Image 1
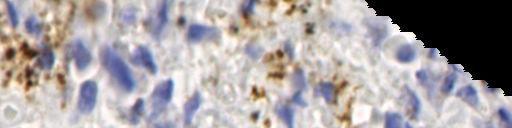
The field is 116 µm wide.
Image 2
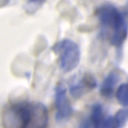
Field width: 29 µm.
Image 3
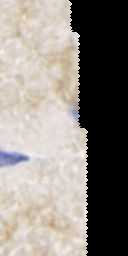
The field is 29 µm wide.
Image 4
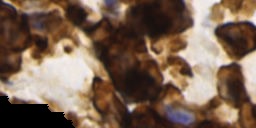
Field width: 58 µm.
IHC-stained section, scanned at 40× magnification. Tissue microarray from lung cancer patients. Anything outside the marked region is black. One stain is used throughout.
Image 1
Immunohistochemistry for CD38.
The field consists mainly of alveoli.
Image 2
This field shows alveoli.
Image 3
Necrosis.
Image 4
Predominantly immune cells.